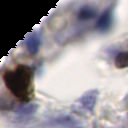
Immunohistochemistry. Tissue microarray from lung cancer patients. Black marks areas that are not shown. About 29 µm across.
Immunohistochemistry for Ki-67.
The field consists mainly of alveoli.